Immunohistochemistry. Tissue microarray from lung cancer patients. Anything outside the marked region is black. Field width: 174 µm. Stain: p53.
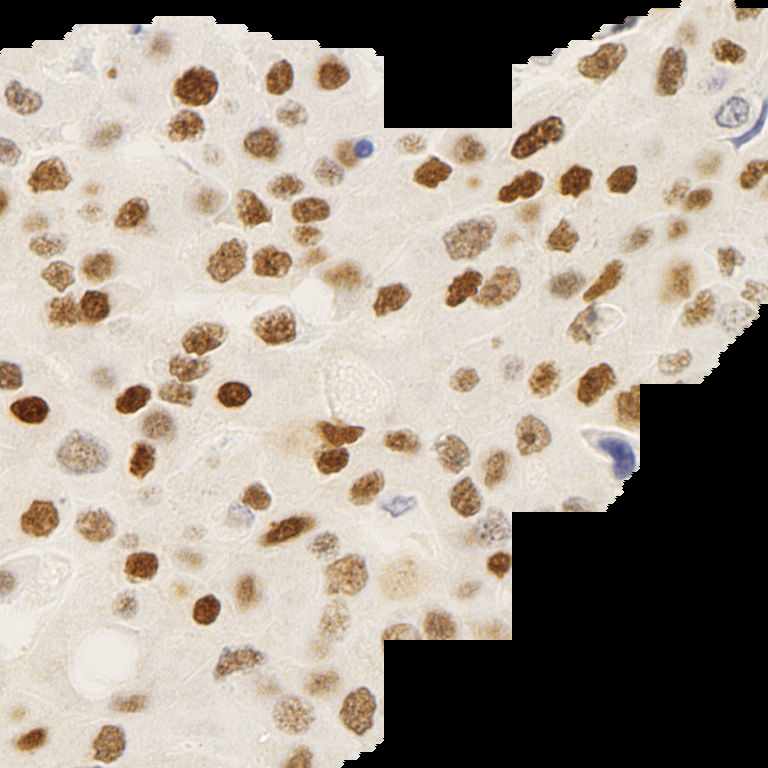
The region was marked as tumor tissue.